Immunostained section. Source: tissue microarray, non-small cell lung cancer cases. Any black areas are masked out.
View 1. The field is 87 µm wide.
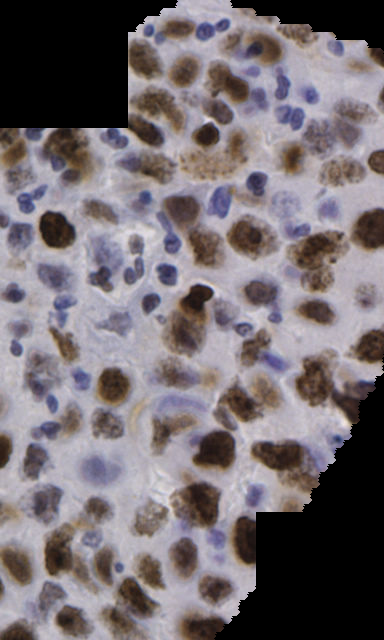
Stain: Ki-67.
{"tissue": "tumor"}
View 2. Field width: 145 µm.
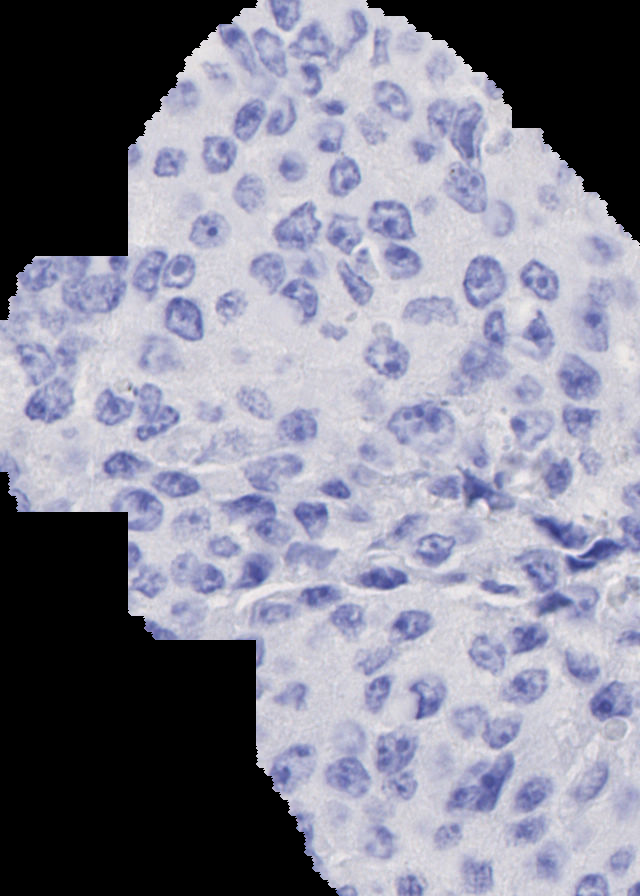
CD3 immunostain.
{"tissue": "tumor"}